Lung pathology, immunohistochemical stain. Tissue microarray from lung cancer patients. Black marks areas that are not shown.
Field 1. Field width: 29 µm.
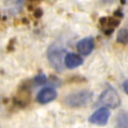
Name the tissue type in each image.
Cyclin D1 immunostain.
Alveoli.
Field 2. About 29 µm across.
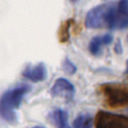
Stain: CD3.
Alveoli.